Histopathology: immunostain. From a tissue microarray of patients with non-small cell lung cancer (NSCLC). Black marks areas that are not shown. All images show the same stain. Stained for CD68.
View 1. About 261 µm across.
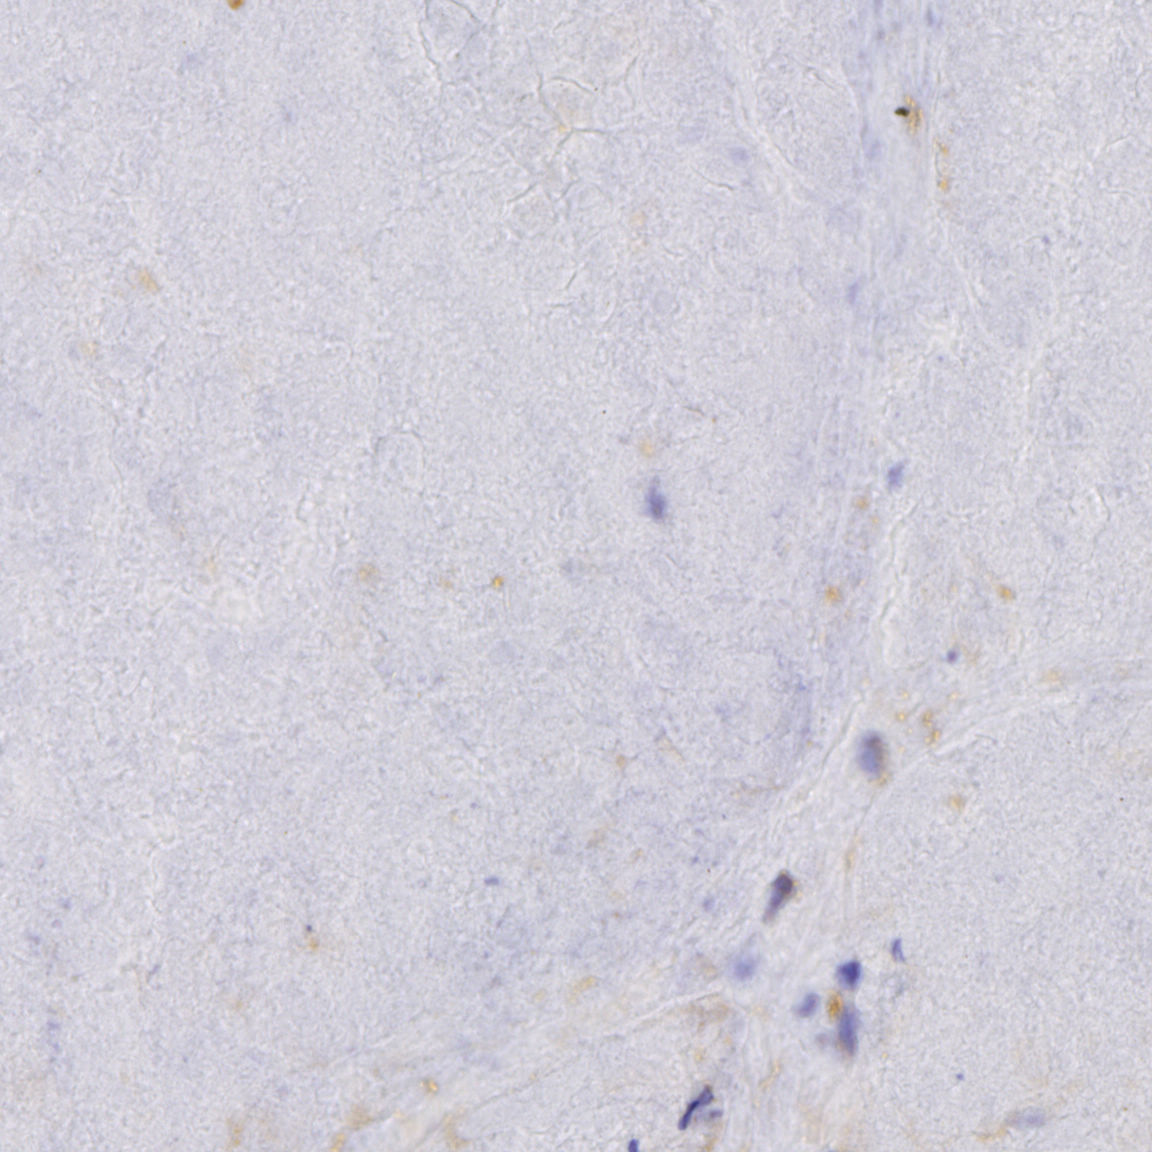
{"tissue": "necrosis"}
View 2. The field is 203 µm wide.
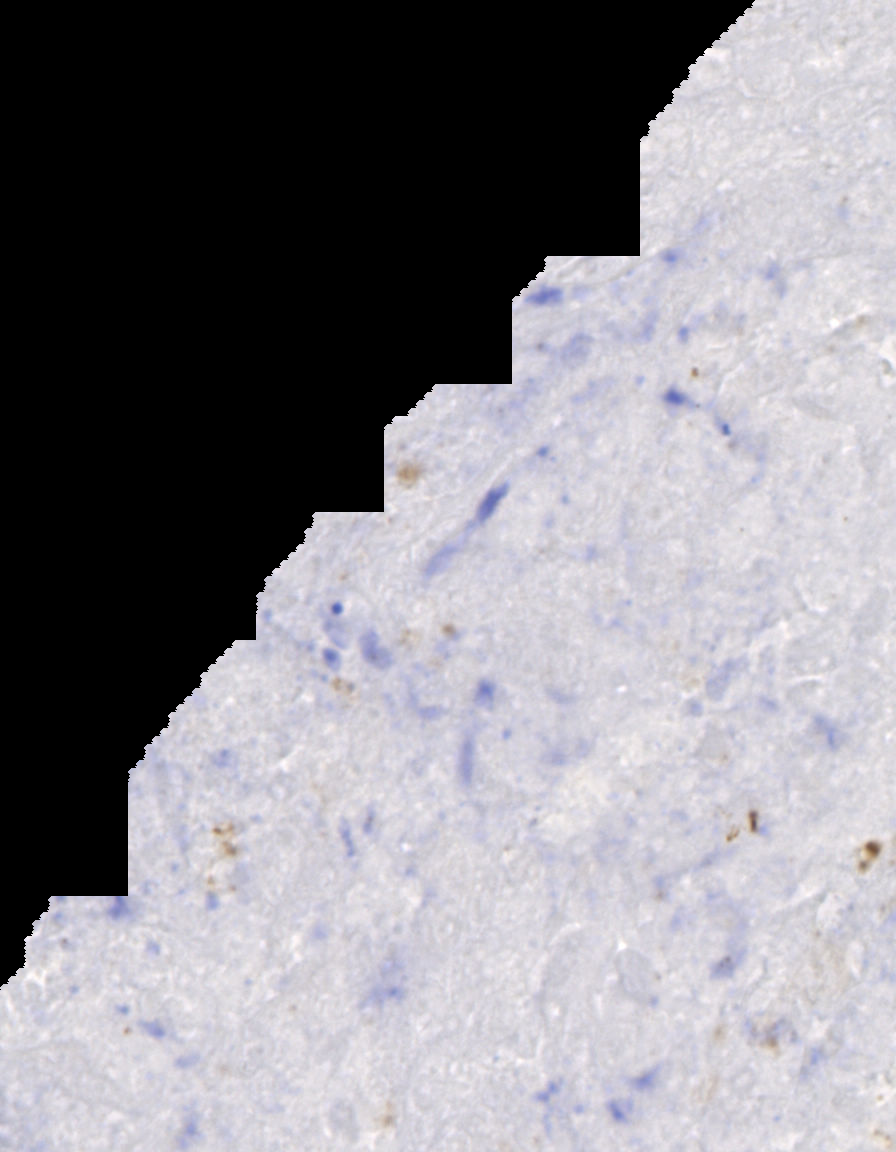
{"tissue": "necrosis"}